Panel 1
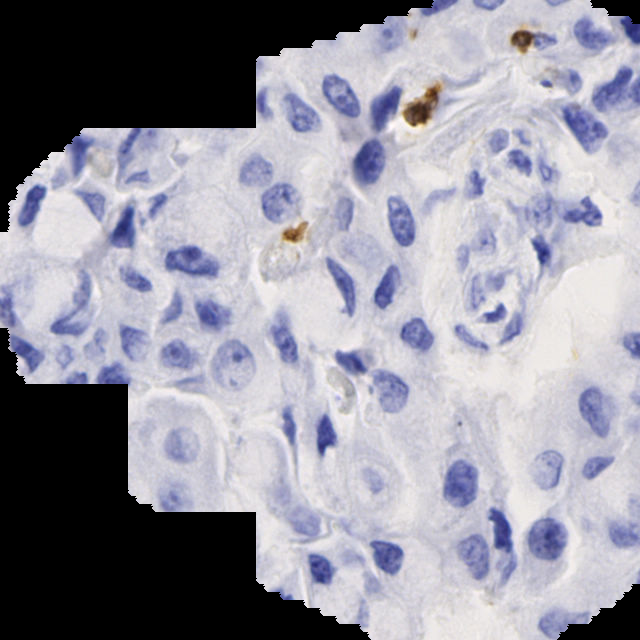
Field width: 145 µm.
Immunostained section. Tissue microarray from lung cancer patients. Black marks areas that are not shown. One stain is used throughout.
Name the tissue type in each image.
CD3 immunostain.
Tumor tissue.
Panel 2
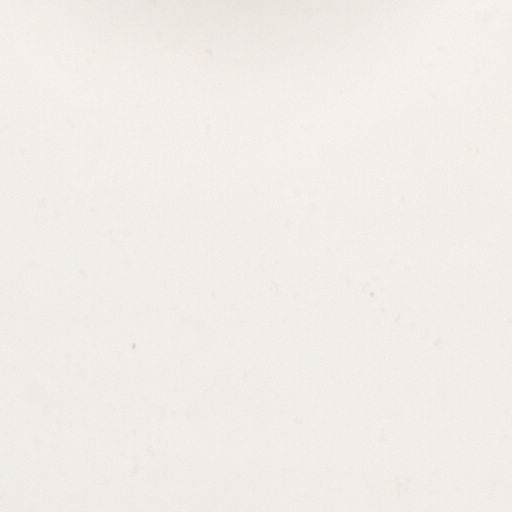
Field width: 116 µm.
Background.
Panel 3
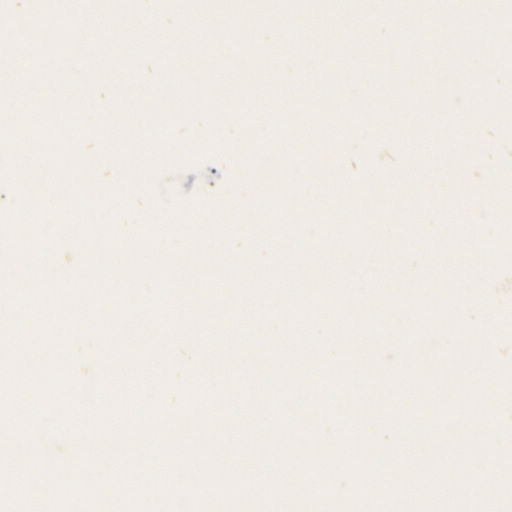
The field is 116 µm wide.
Background.
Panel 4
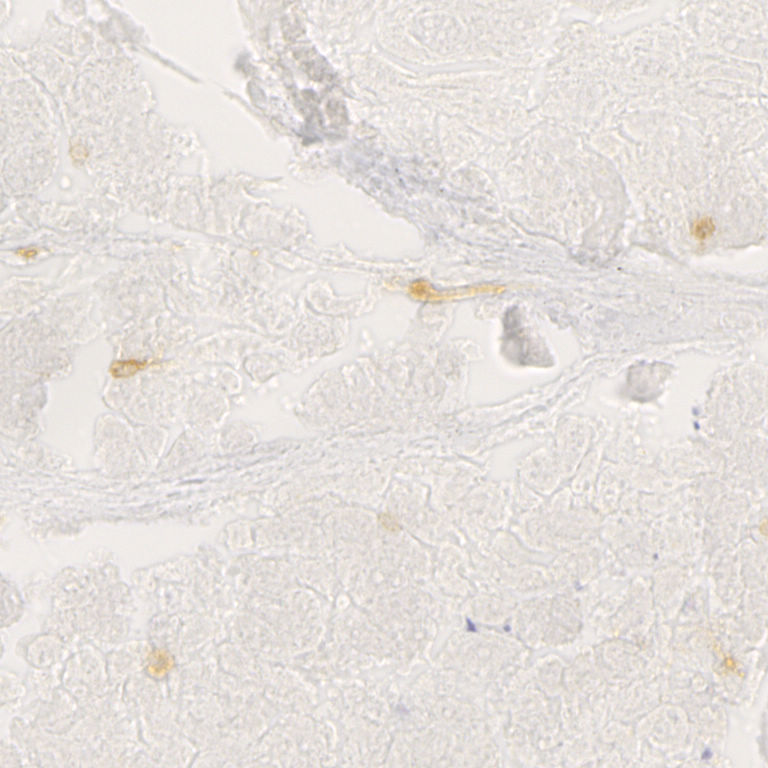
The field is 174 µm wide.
Necrotic tissue.